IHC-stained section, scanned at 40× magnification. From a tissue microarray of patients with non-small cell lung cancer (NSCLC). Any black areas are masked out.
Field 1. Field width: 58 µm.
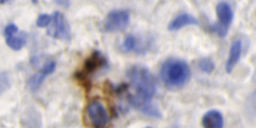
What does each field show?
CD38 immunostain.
Alveolar tissue.
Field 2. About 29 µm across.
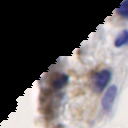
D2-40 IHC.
Alveolar tissue.
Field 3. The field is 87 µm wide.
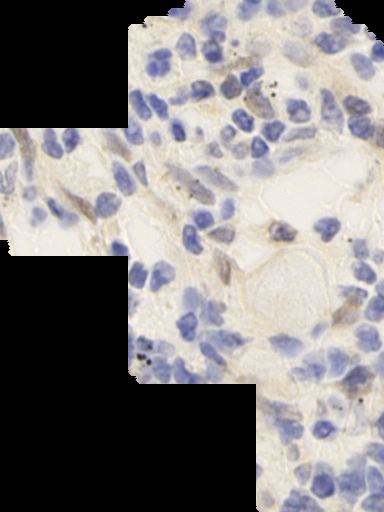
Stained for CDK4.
Immune cells.